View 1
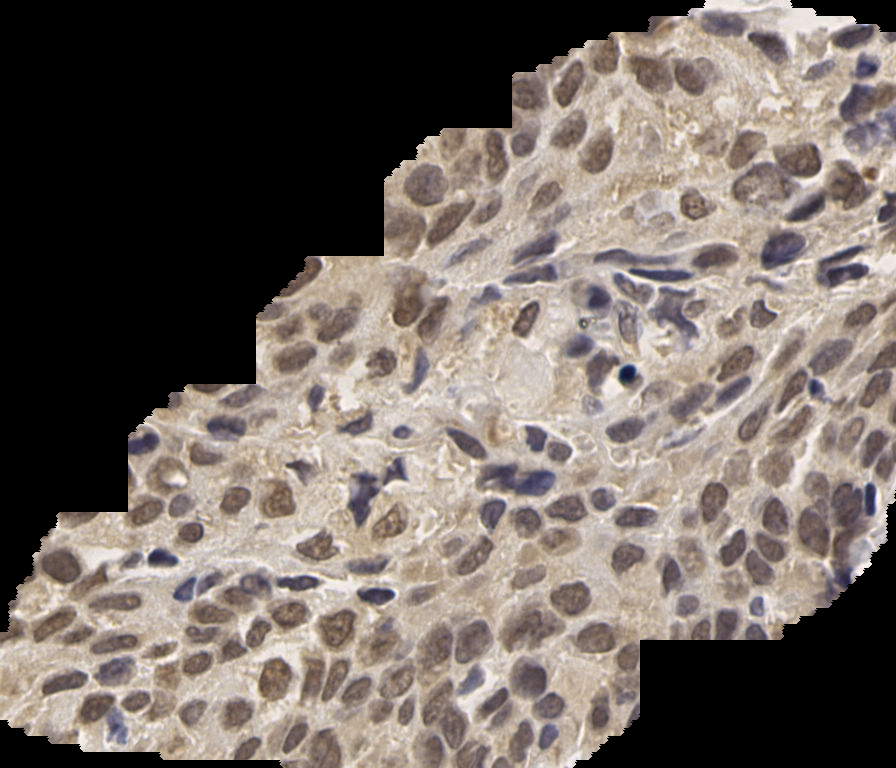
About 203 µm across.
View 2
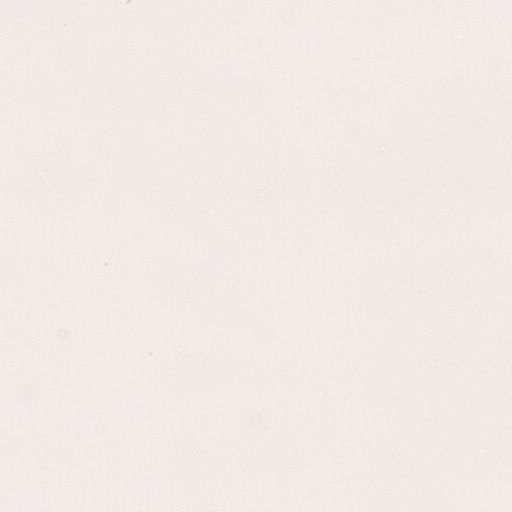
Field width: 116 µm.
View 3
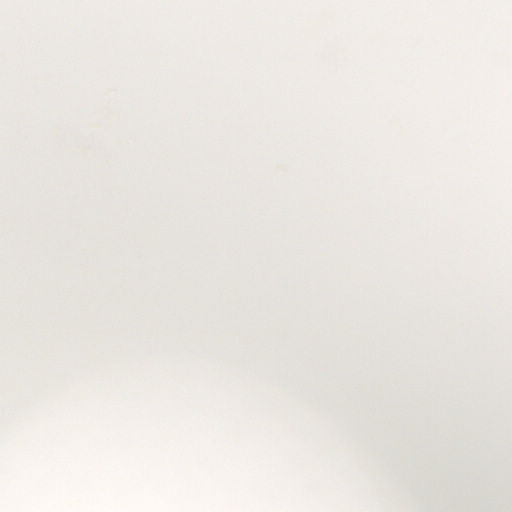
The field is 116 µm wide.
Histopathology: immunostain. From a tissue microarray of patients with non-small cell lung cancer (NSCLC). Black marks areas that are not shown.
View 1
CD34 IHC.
The field consists mainly of tumor tissue.
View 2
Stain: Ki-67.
Labeled "background".
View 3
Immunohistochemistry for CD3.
Background.